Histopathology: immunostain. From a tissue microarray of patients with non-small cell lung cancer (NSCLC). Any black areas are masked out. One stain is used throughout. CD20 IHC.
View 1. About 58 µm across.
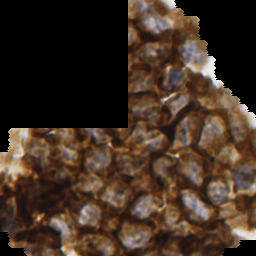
Immune cells.
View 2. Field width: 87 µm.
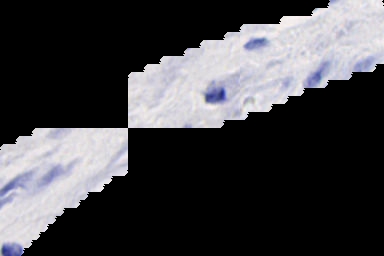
The region was marked as stromal tissue.